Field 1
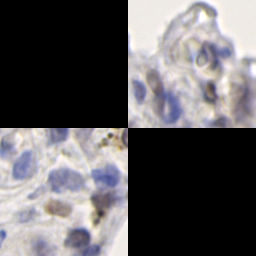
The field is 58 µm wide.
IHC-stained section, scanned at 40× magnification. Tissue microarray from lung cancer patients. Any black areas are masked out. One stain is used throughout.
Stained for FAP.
Predominantly alveolar tissue.
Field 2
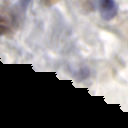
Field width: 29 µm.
The field consists mainly of alveolar tissue.